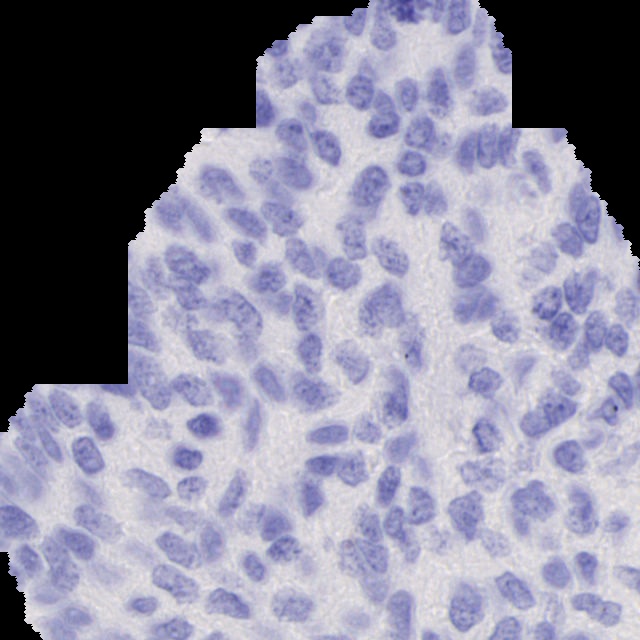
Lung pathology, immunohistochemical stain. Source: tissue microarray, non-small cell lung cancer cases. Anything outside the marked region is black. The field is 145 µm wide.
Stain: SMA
Tissue: tumor